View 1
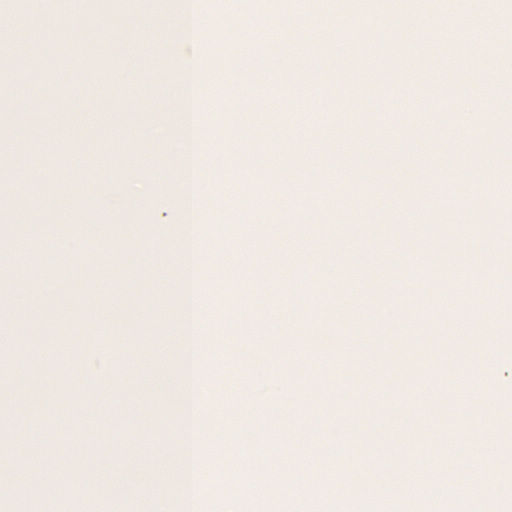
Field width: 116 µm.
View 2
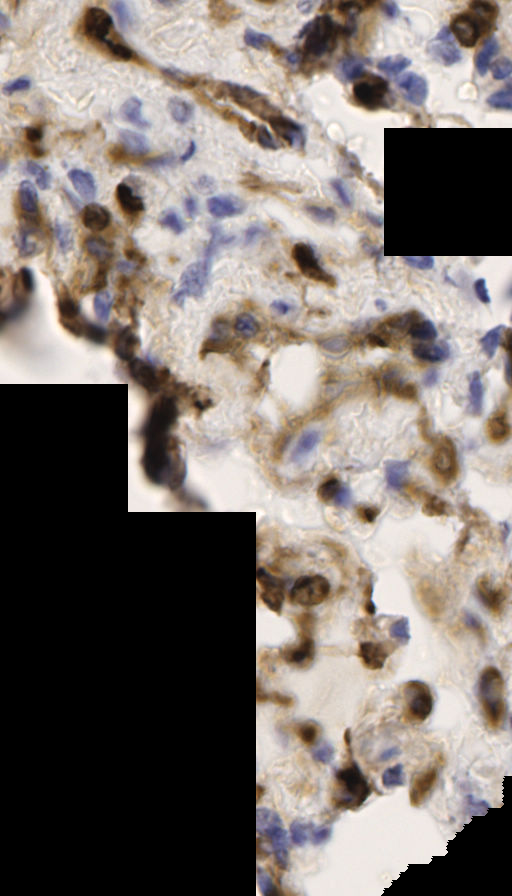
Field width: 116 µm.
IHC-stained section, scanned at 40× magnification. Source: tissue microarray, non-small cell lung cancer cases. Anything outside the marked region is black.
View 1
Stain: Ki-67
Tissue: background
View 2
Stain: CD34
Tissue: alveoli